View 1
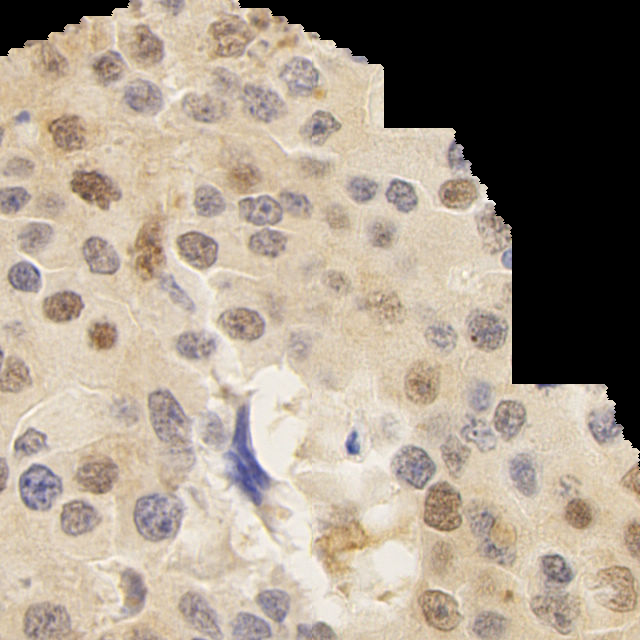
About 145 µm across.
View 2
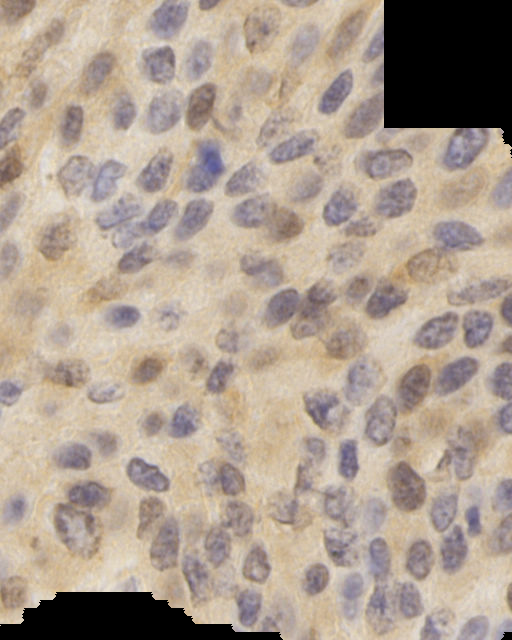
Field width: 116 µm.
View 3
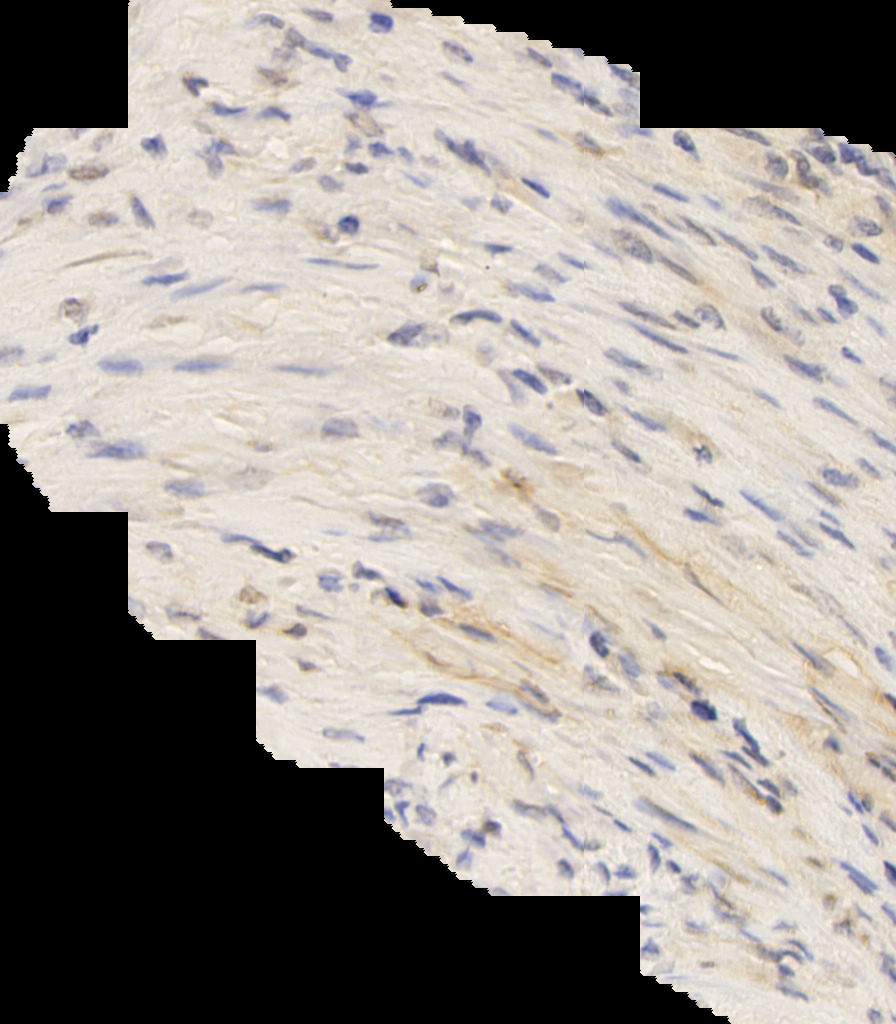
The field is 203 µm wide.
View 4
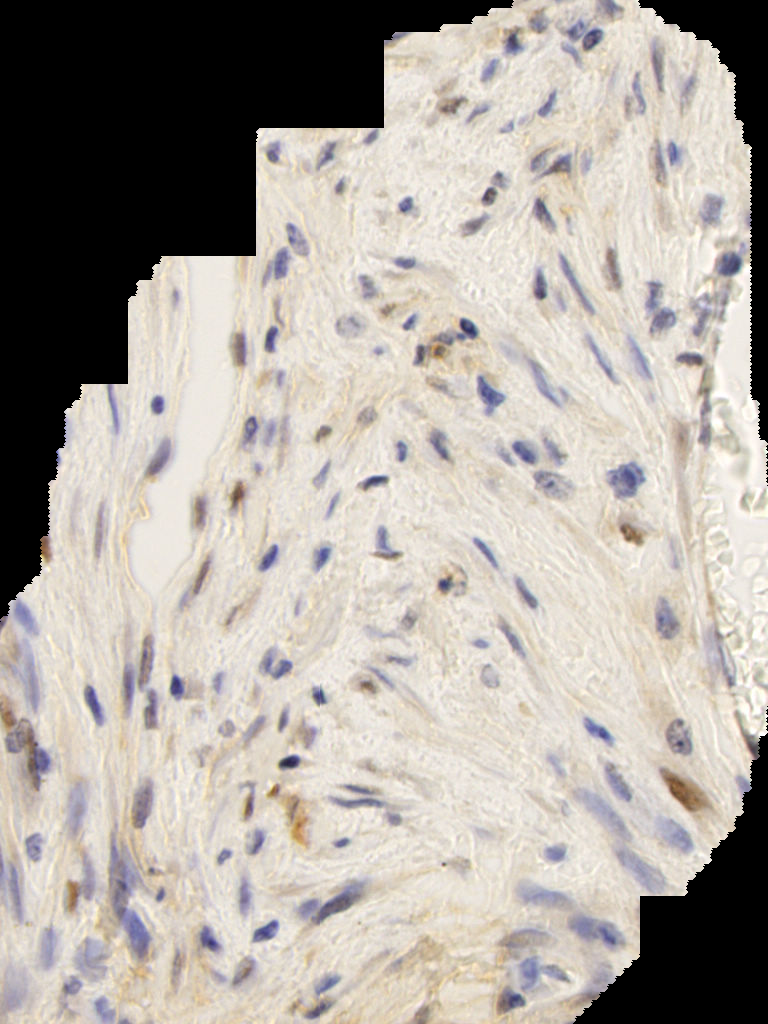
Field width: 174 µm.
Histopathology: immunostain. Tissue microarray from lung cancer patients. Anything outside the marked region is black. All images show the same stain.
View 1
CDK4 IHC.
Tissue type: tumor cells.
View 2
This field shows tumor cells.
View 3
Predominantly stroma.
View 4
Stroma.